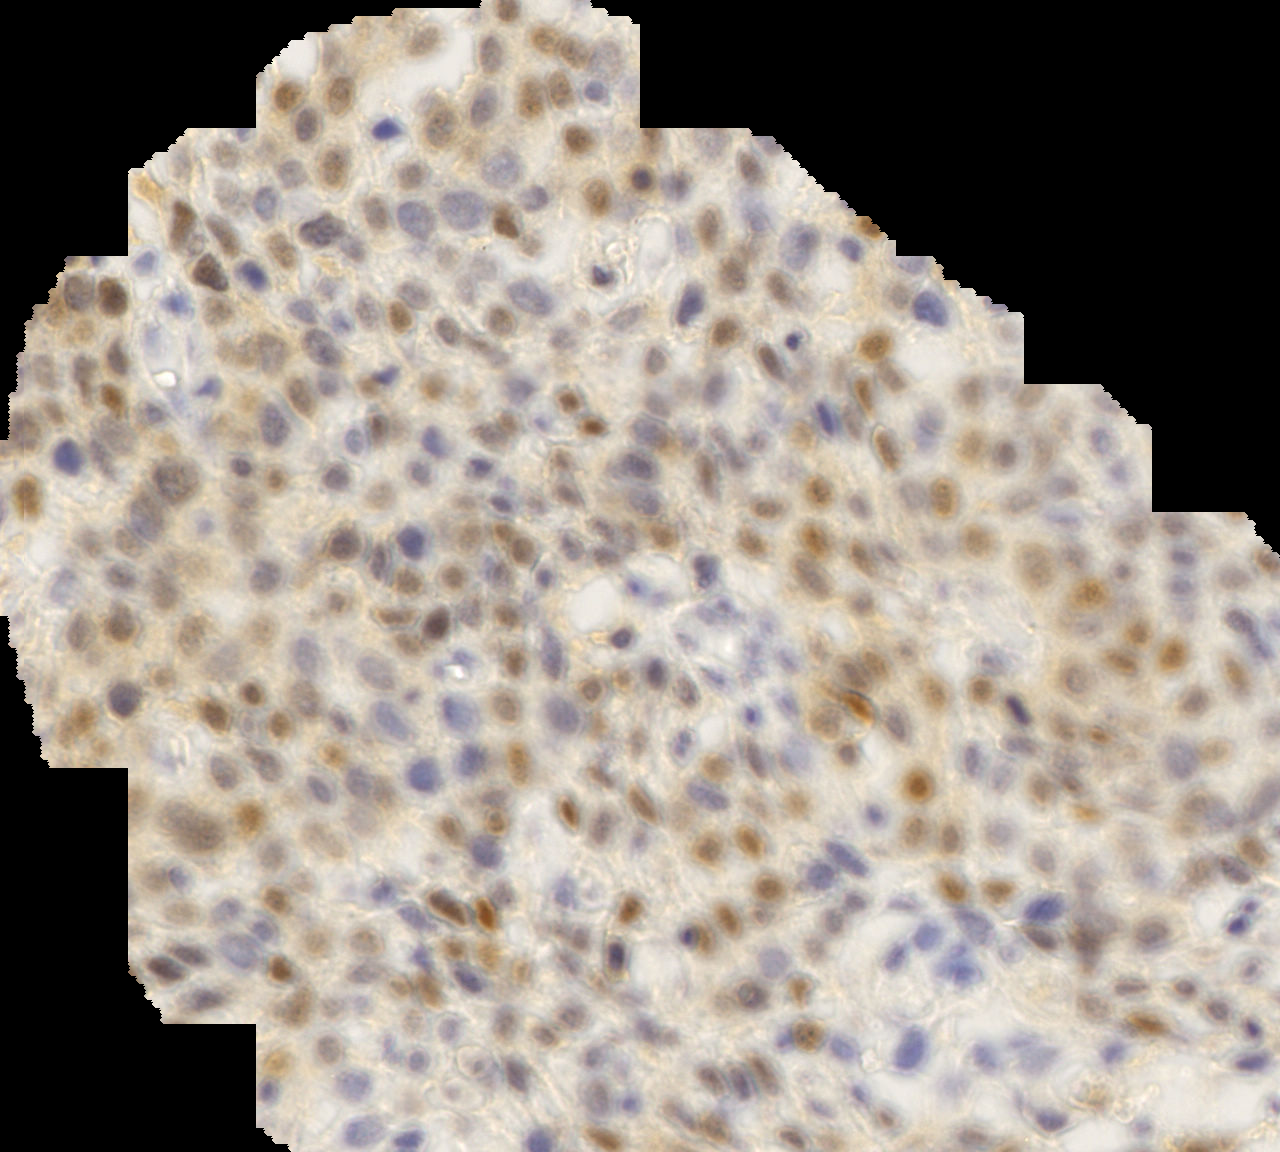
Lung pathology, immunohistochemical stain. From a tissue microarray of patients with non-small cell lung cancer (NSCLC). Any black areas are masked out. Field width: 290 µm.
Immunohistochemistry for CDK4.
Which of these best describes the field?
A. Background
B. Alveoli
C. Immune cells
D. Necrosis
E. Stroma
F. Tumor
F. Tumor